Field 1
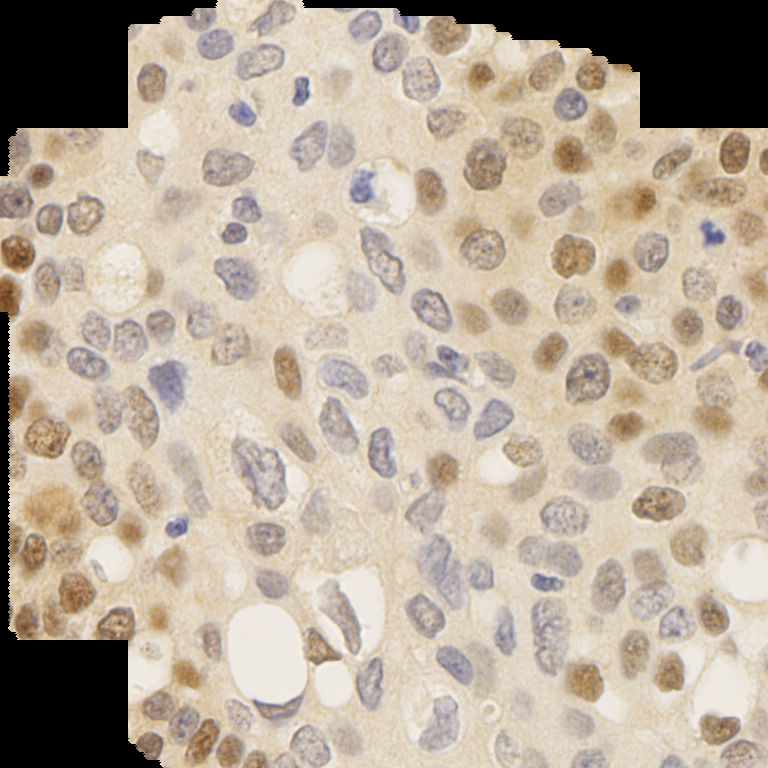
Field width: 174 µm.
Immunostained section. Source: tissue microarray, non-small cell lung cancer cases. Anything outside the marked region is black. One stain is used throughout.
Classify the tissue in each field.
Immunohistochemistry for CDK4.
Tumor.
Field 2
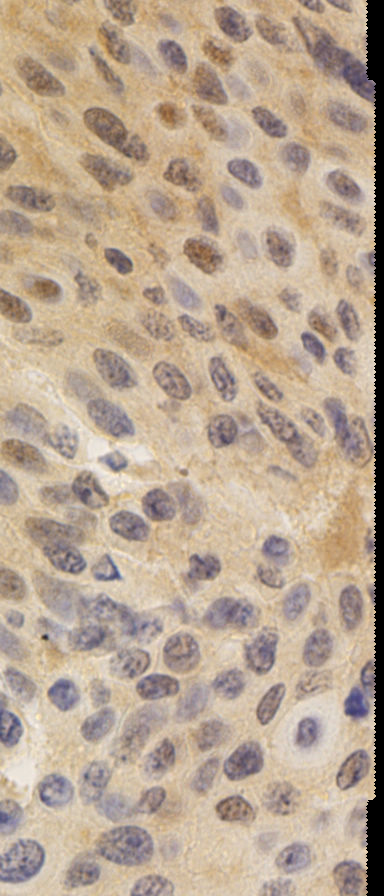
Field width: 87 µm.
Tumor.
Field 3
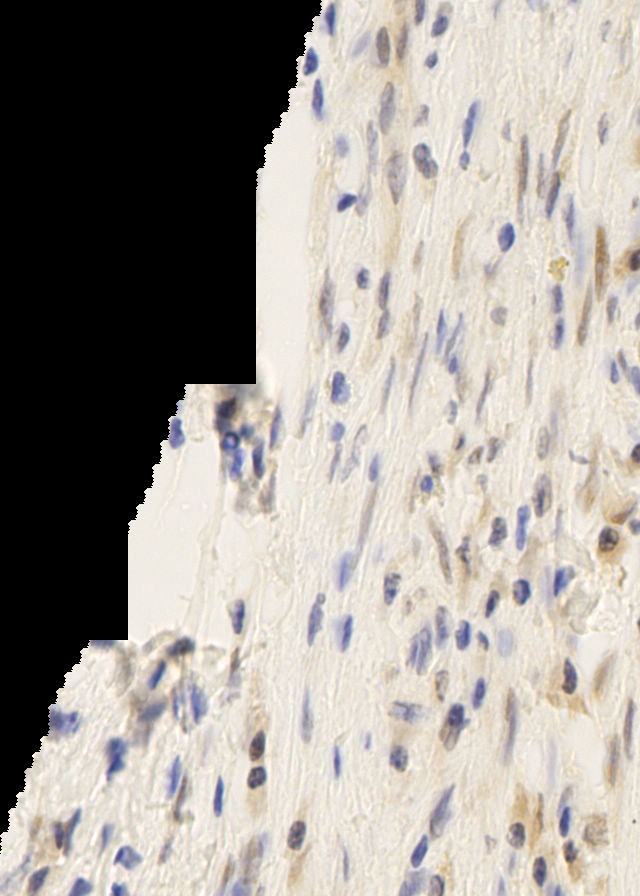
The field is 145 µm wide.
Stroma.
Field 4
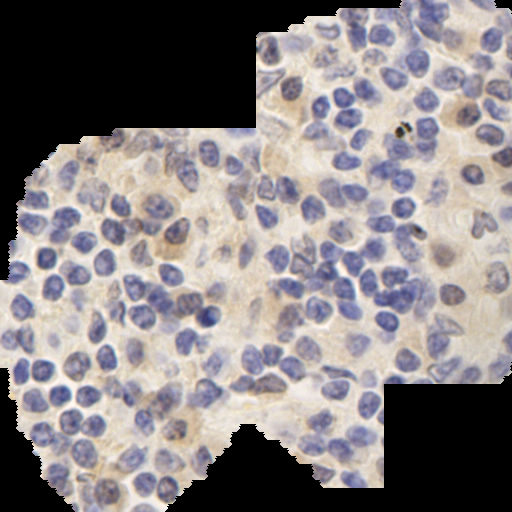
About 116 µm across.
Immune cells.